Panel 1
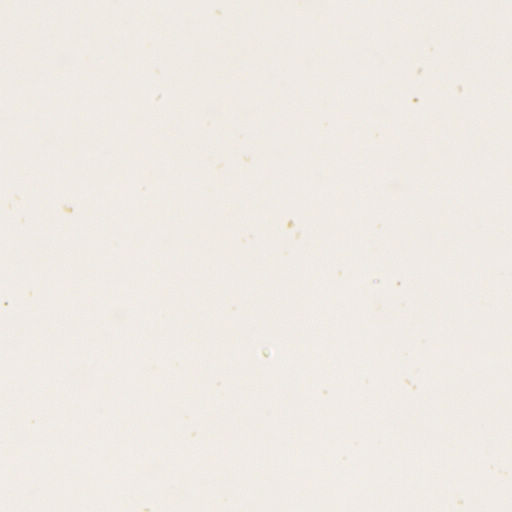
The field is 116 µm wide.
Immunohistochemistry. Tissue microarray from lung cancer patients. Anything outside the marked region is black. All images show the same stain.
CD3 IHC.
Background.
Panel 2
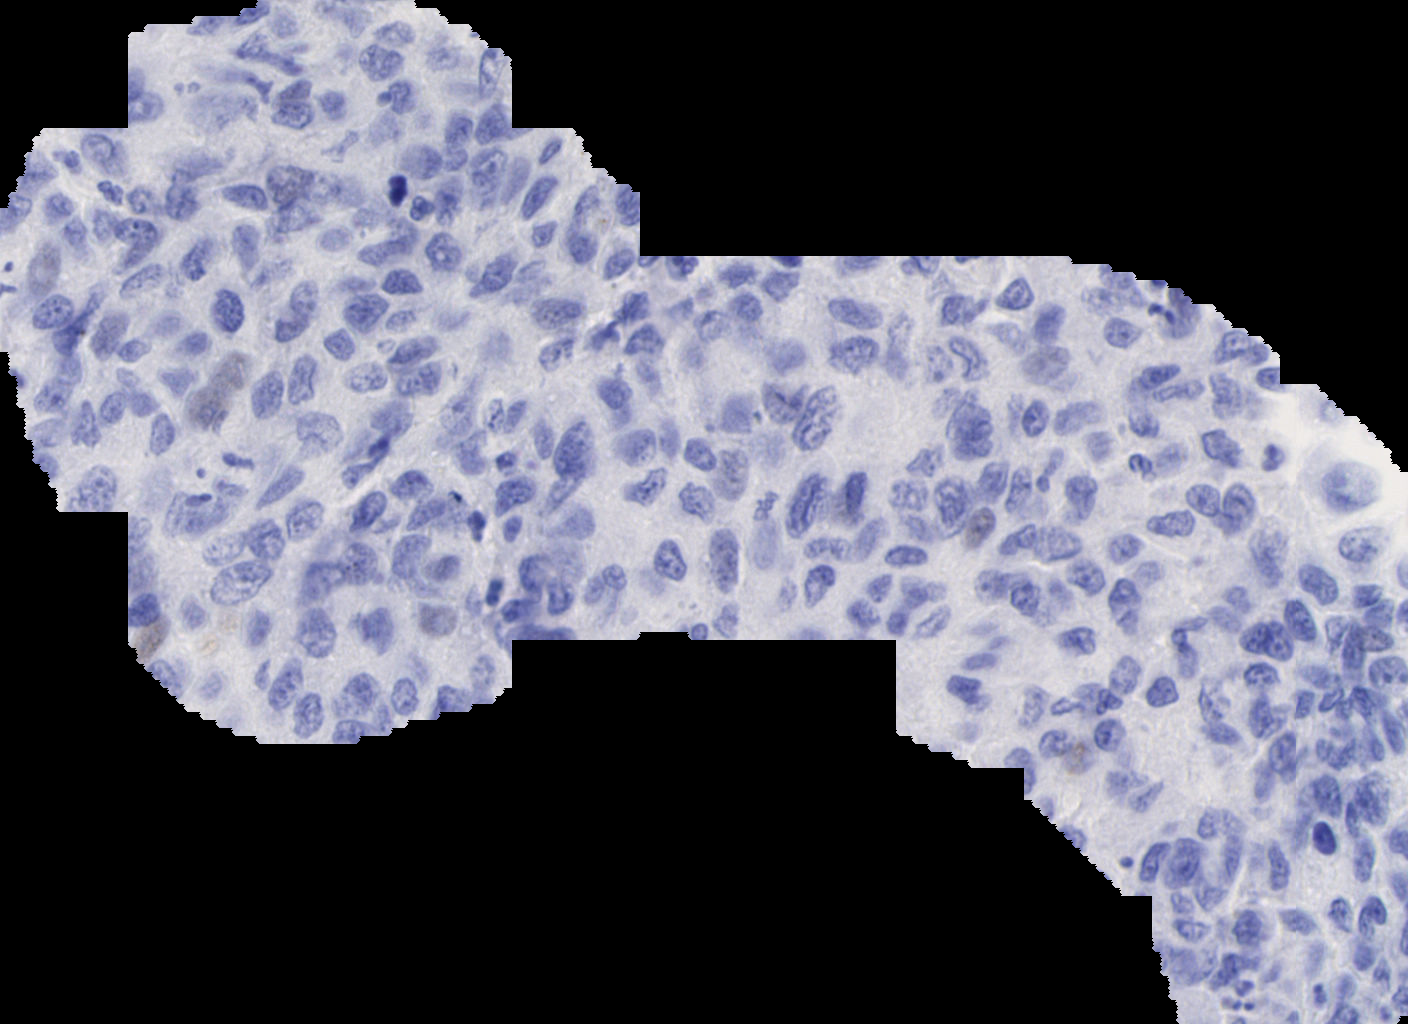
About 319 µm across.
Tissue type: tumor tissue.
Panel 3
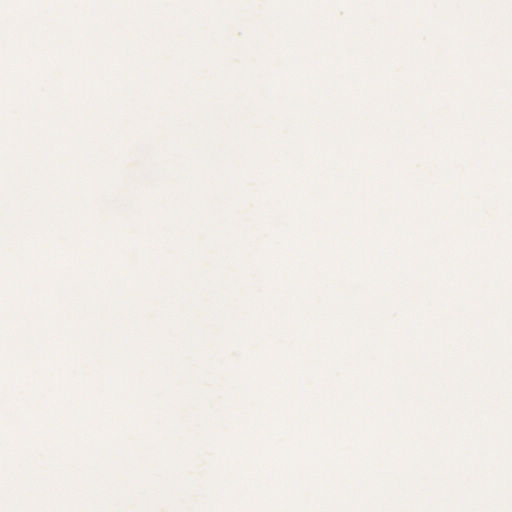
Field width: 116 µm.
Tissue type: background.
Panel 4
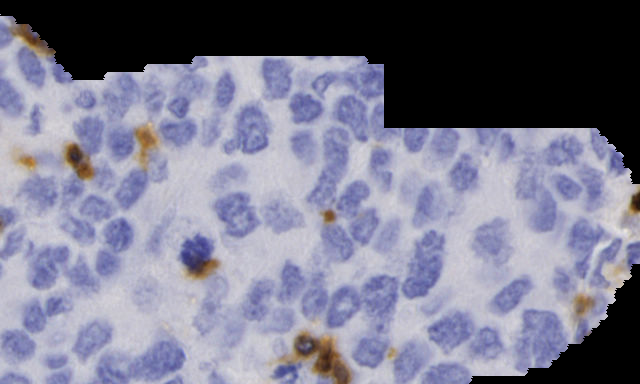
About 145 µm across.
This field shows tumor tissue.